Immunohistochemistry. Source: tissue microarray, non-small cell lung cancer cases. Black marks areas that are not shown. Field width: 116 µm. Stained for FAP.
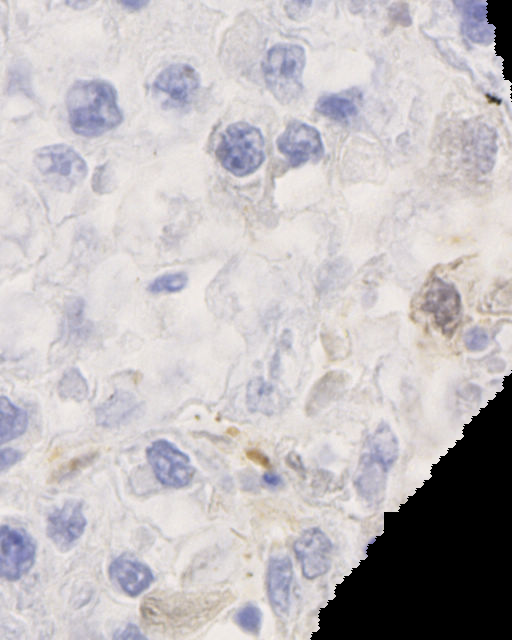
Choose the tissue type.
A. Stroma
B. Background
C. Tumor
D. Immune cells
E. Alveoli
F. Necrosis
C. Tumor